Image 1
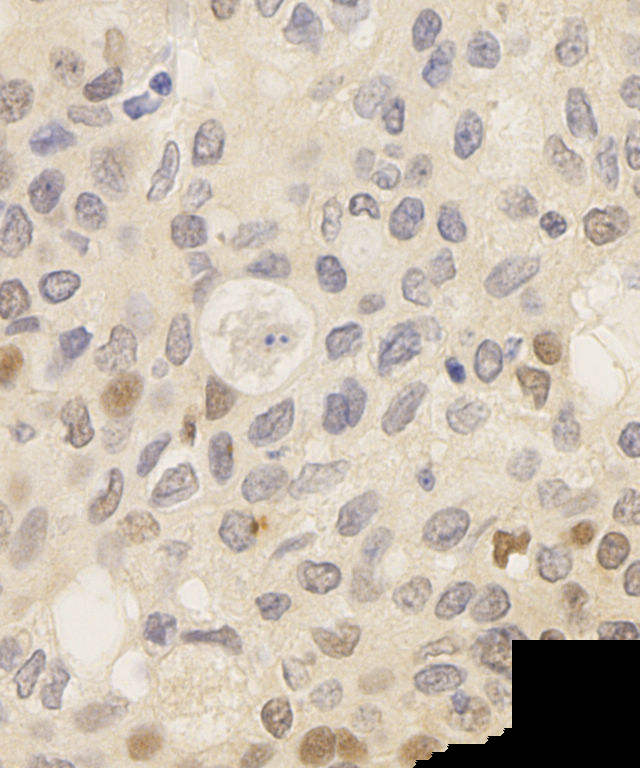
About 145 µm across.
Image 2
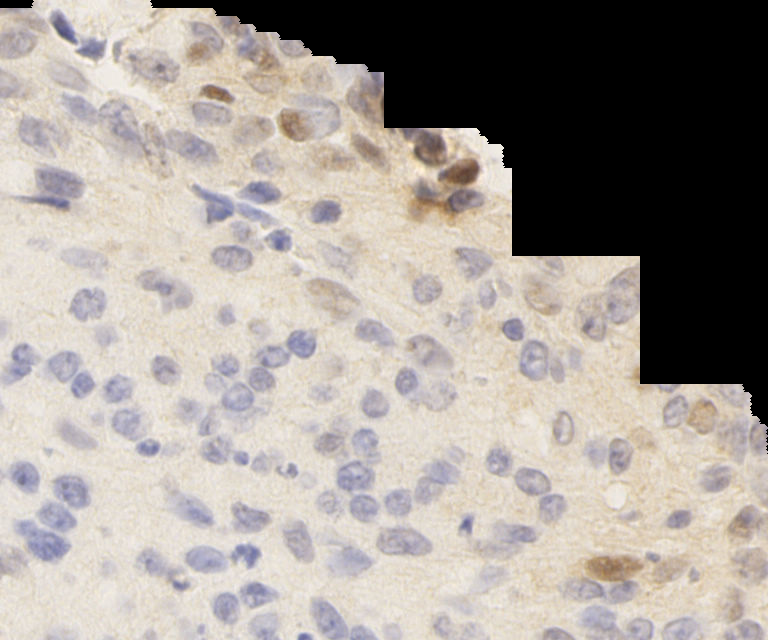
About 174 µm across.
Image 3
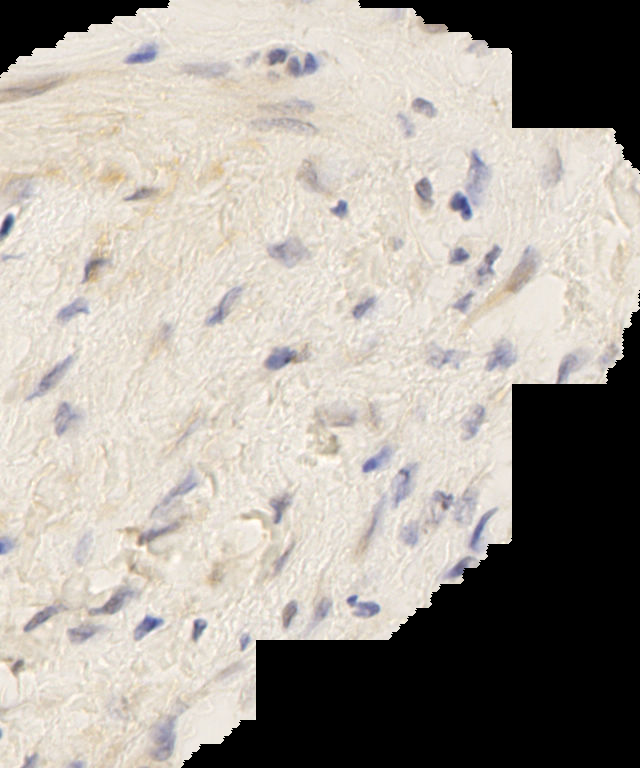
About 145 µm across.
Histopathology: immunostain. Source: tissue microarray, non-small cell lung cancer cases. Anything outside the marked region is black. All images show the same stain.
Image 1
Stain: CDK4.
{"tissue": "tumor"}
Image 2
{"tissue": "tumor"}
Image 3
{"tissue": "stroma"}